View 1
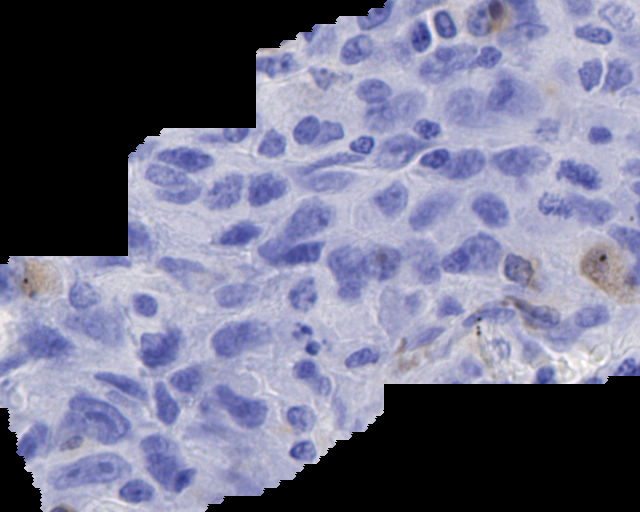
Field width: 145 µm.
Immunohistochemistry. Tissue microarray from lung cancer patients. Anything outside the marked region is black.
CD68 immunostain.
The region was marked as tumor.
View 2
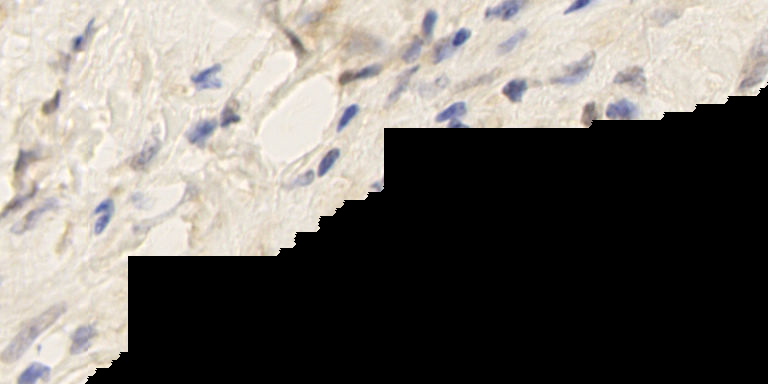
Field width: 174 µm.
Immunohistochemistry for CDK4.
The field consists mainly of stromal tissue.
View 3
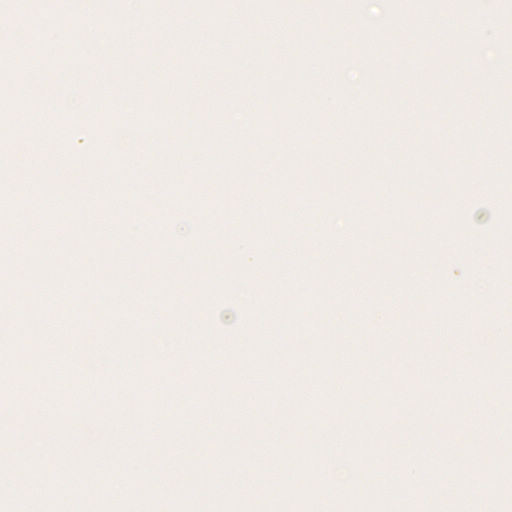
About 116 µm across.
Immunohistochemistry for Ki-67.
Labeled "background".